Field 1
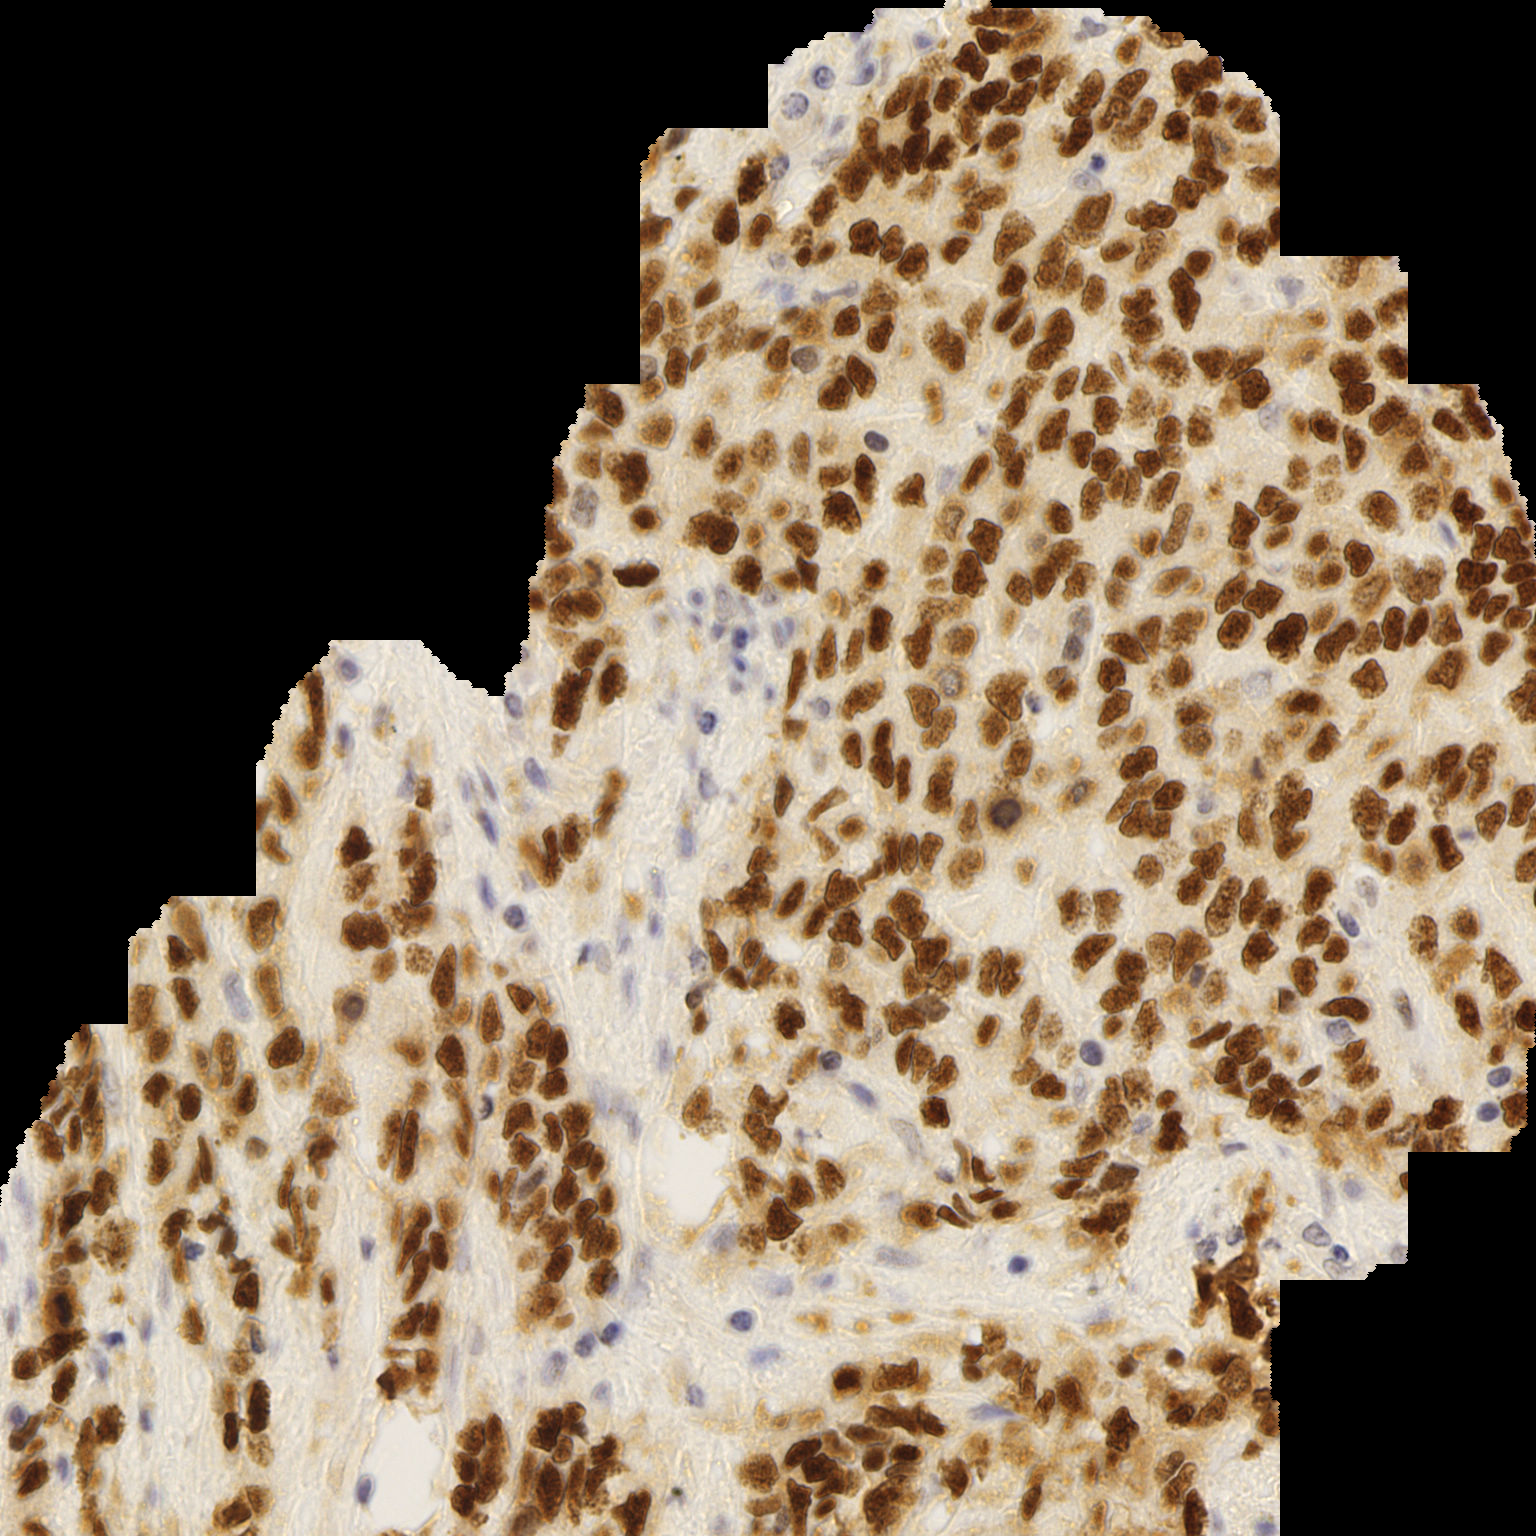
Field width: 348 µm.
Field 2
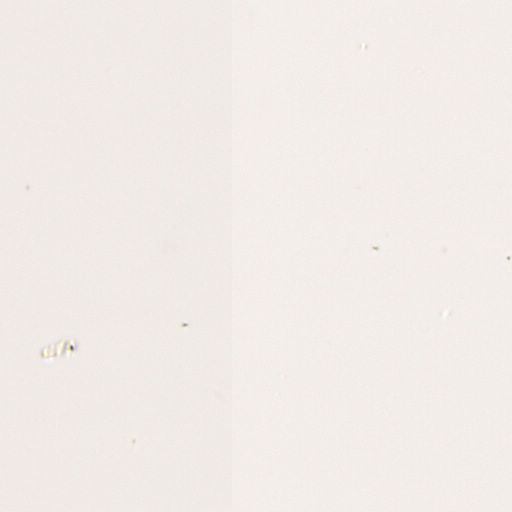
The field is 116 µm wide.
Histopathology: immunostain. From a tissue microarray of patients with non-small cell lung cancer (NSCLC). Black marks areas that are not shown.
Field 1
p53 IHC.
Predominantly tumor cells.
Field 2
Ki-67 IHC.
Labeled "background".